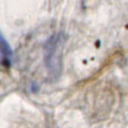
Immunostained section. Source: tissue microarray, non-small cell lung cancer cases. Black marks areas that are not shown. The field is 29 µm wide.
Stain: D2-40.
The field consists mainly of alveoli.